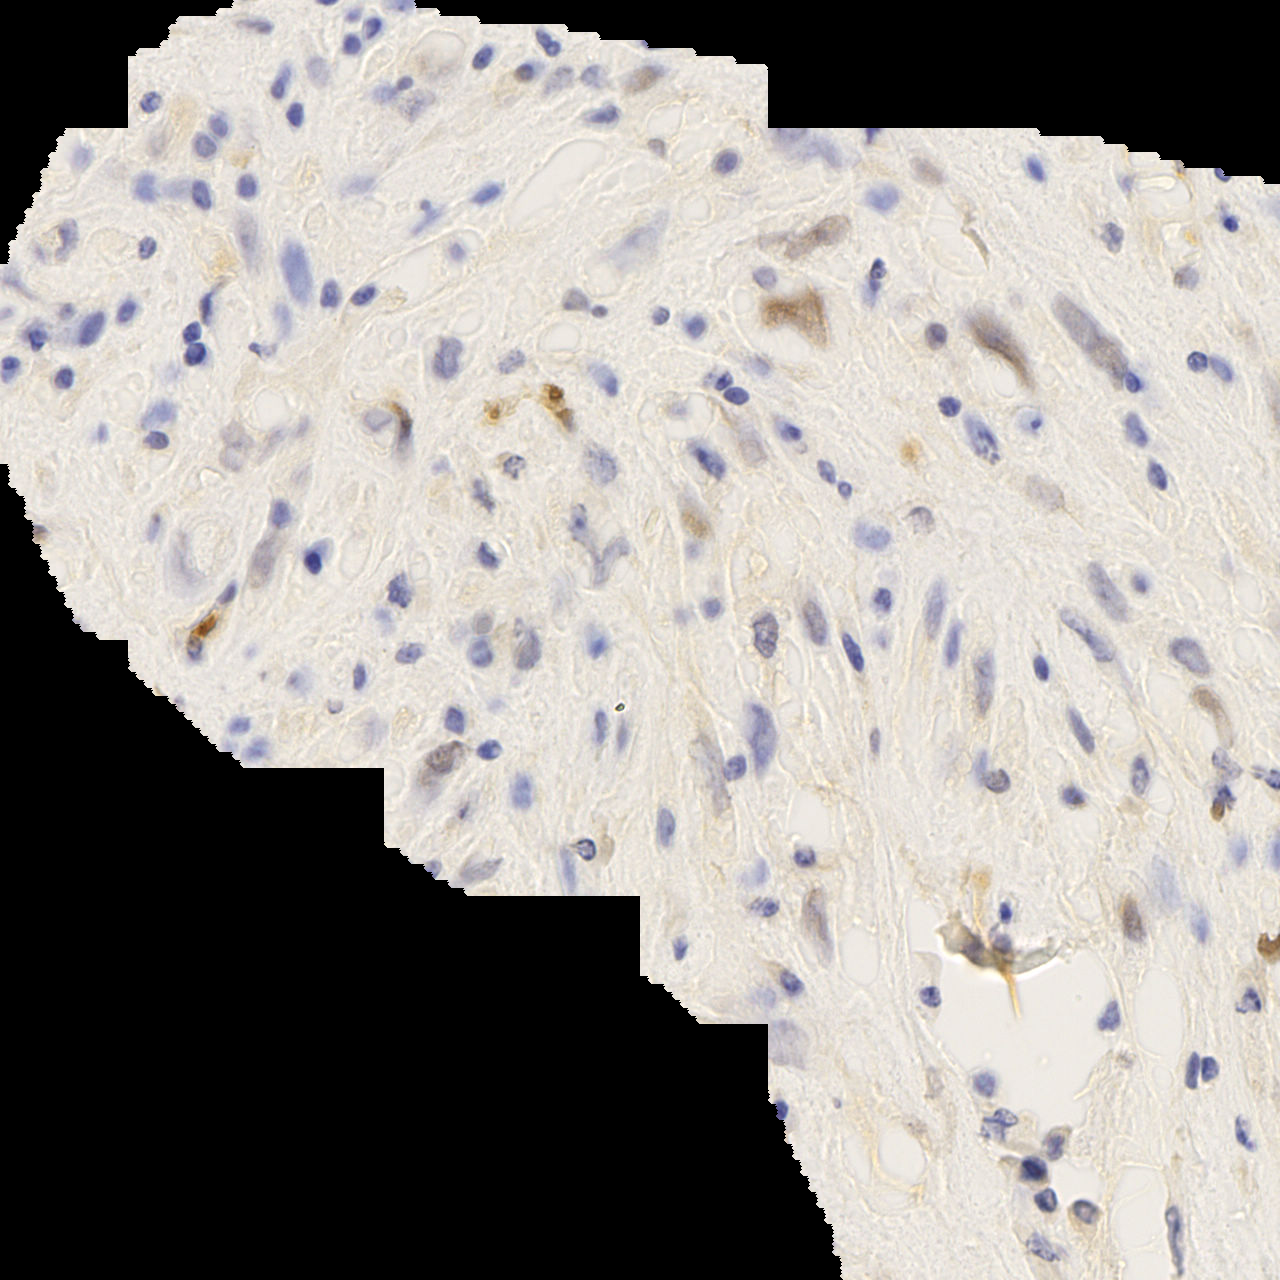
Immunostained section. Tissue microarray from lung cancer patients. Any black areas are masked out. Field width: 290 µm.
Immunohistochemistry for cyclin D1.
The region was marked as stroma.